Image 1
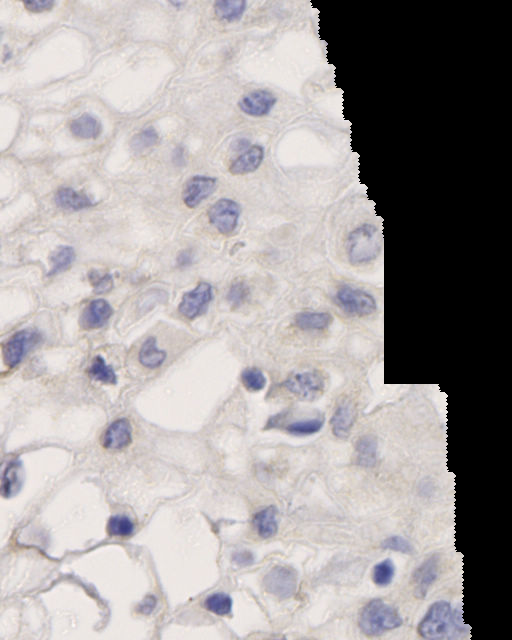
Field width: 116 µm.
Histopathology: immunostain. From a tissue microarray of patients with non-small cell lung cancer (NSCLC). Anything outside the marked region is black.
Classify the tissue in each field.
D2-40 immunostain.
Tumor.
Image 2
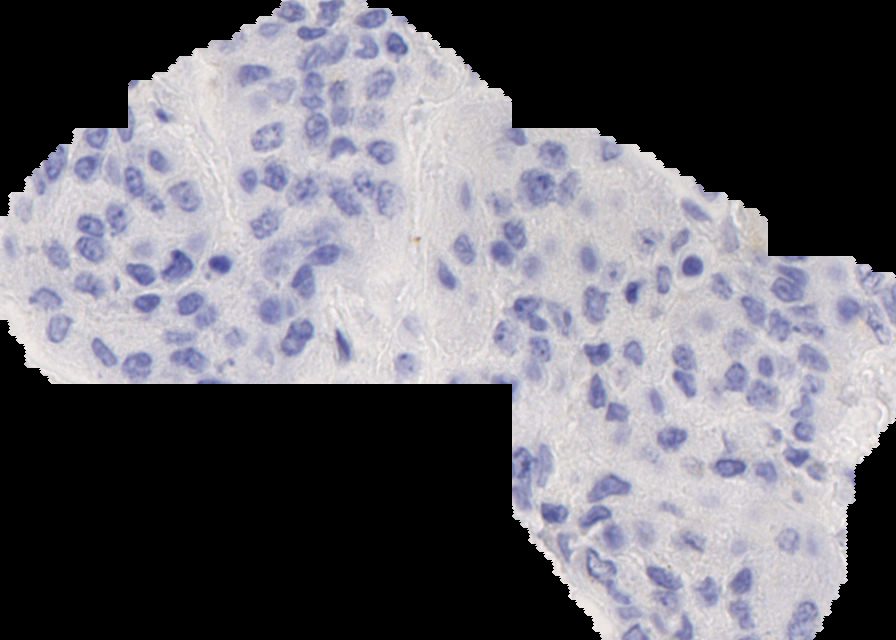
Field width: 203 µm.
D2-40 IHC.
Tumor.